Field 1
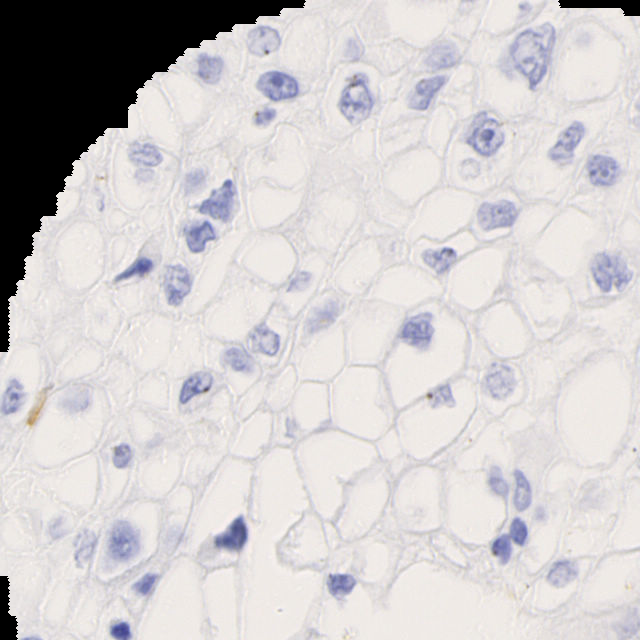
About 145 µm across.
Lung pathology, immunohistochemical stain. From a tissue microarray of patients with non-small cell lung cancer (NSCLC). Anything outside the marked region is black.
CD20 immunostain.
Predominantly tumor tissue.
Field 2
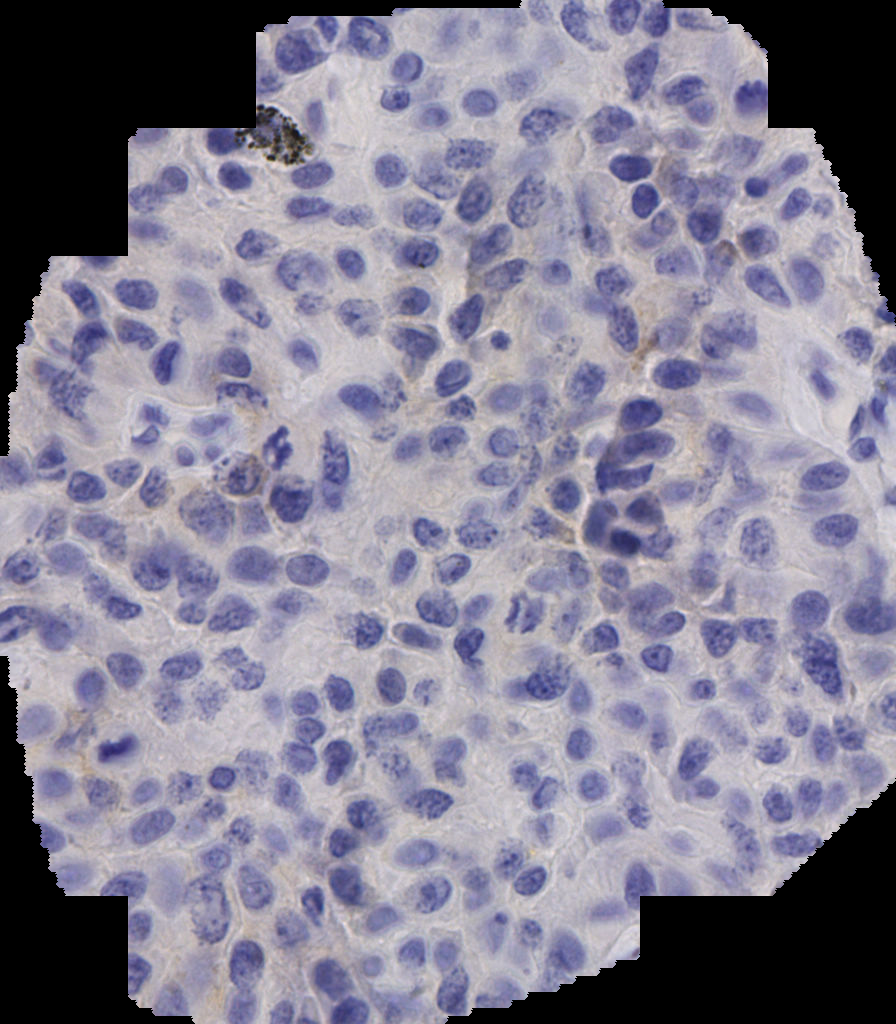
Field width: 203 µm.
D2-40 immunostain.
Tissue type: tumor tissue.